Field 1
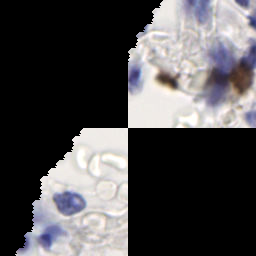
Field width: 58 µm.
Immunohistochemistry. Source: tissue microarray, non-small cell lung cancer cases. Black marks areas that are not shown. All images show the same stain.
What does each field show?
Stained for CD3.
Alveoli.
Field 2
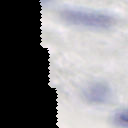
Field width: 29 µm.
Alveoli.